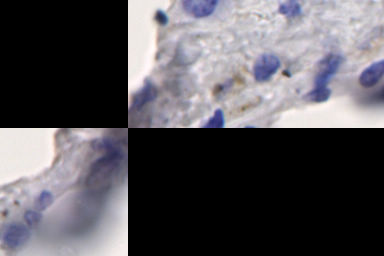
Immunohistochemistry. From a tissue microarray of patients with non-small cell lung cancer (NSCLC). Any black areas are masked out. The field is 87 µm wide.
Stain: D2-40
Tissue: alveoli